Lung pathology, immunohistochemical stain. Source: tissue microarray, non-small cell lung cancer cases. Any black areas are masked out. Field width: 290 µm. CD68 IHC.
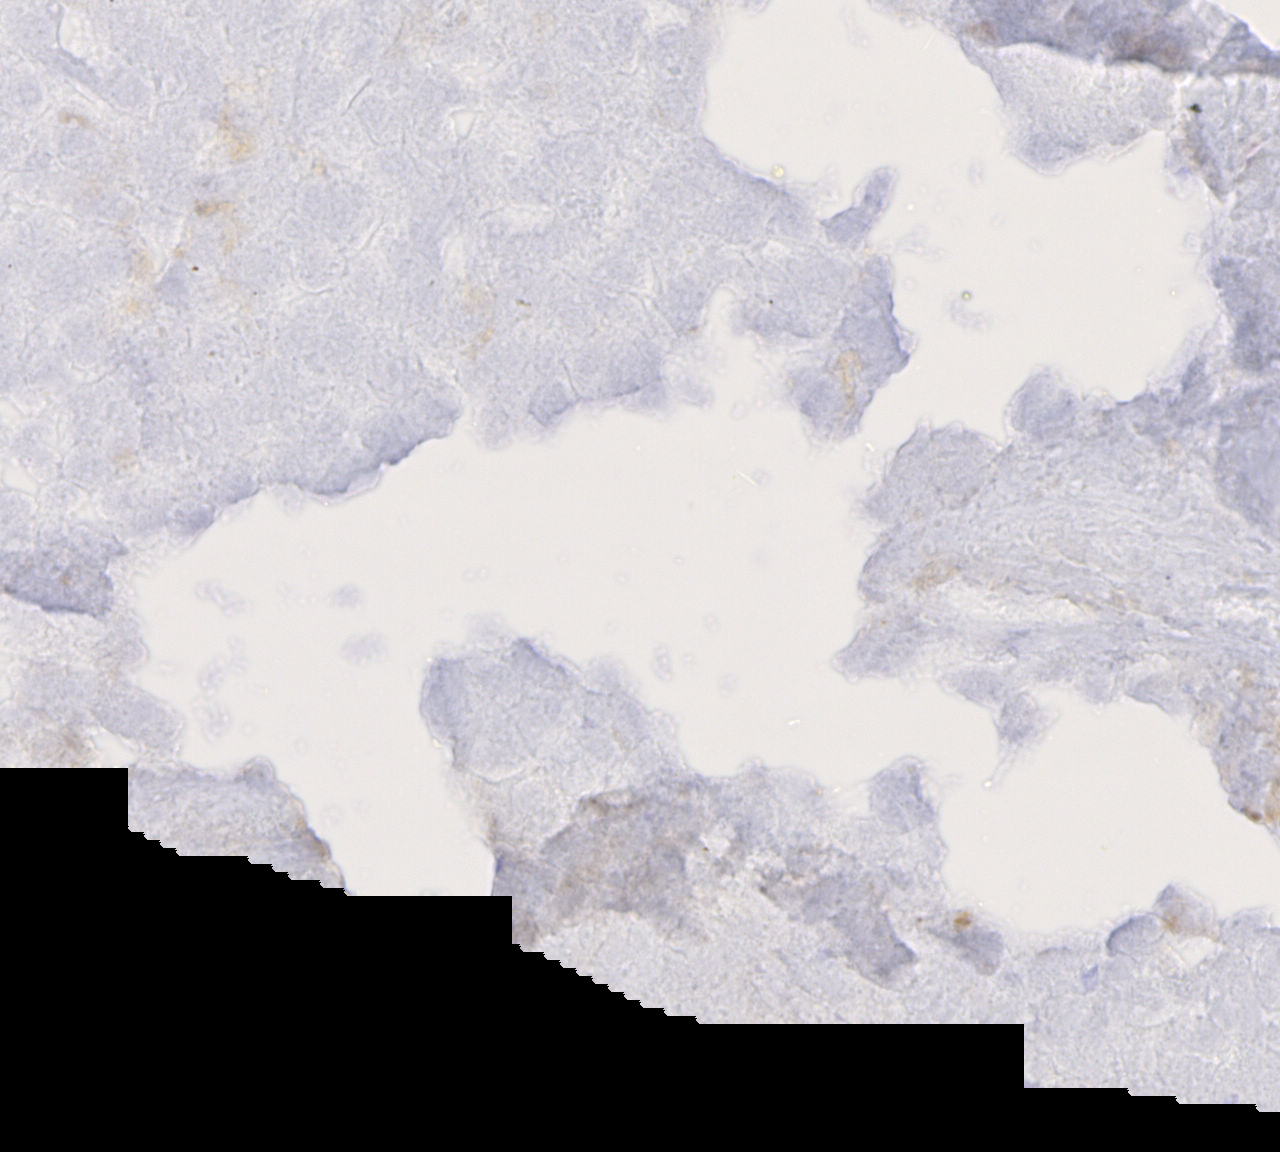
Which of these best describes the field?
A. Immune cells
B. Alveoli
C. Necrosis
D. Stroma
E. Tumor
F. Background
C. Necrosis